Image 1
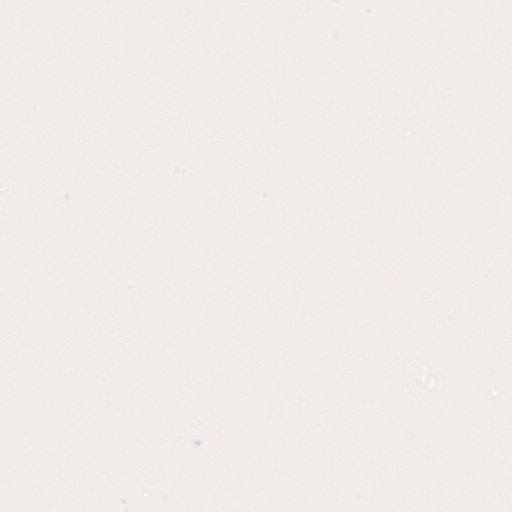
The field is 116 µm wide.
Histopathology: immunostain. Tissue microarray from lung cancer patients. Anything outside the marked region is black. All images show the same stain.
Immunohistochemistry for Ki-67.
Background.
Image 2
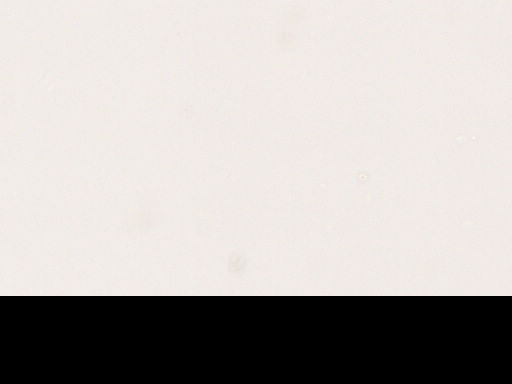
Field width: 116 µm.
Background.
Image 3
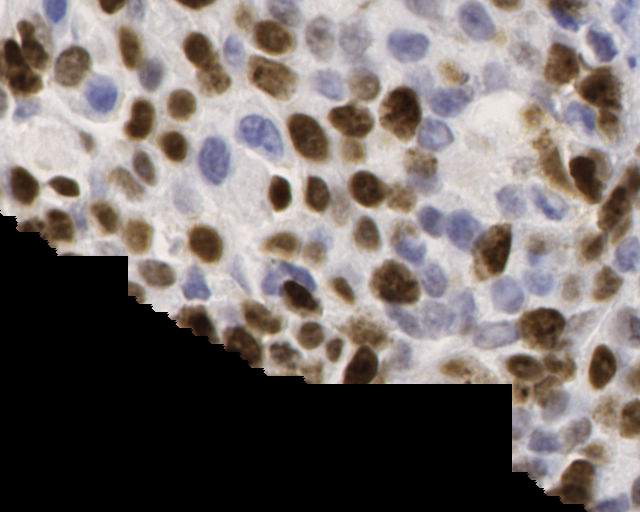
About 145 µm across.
Tissue type: tumor cells.